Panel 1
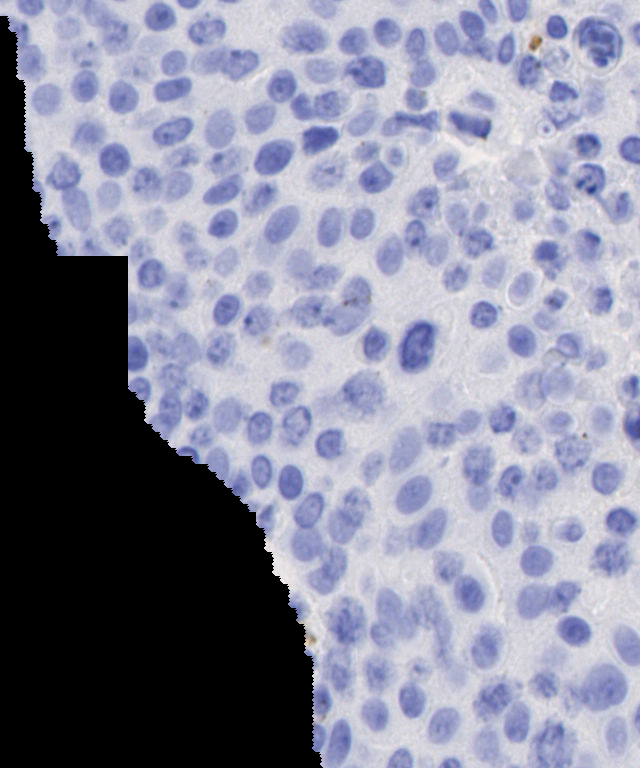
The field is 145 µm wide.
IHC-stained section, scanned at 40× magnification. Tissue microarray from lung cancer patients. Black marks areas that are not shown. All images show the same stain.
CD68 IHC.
Tissue type: tumor cells.
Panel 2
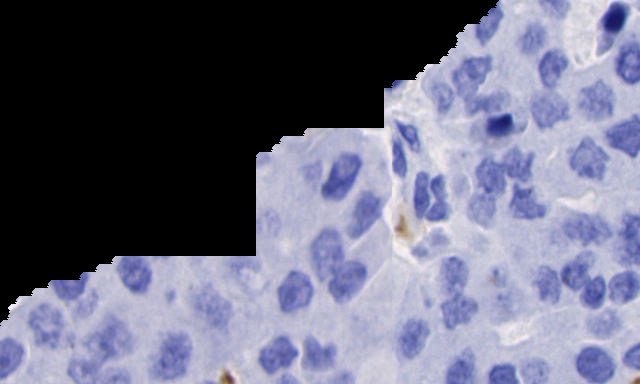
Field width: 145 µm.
Tumor cells.
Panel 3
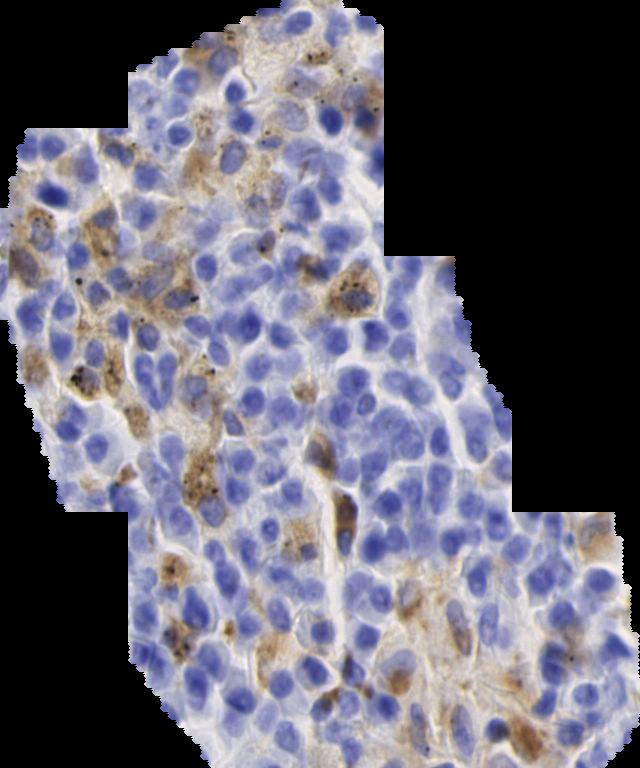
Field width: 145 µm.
Tissue type: immune cells.
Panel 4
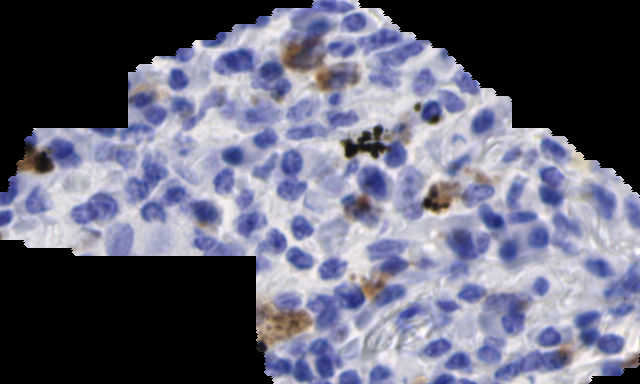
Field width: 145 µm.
This field shows immune cells.